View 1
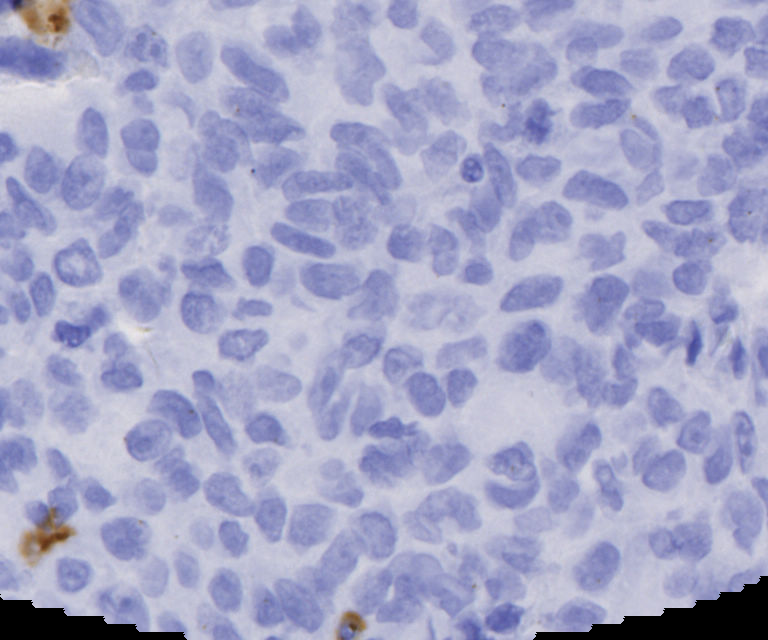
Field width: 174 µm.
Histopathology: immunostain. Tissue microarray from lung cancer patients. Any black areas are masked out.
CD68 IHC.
The field consists mainly of tumor tissue.
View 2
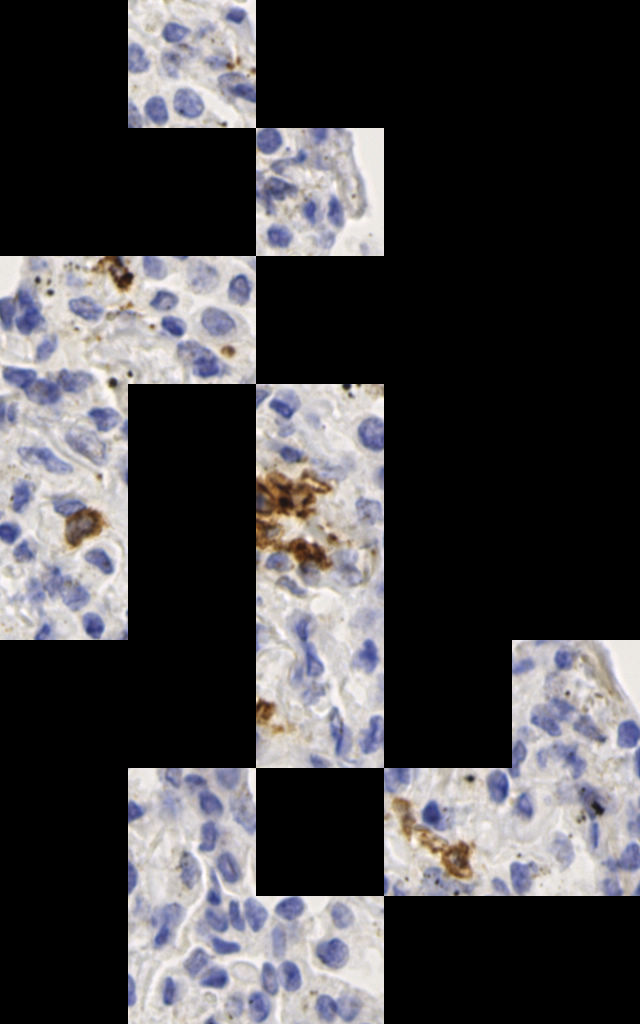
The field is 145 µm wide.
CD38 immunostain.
Predominantly alveoli.
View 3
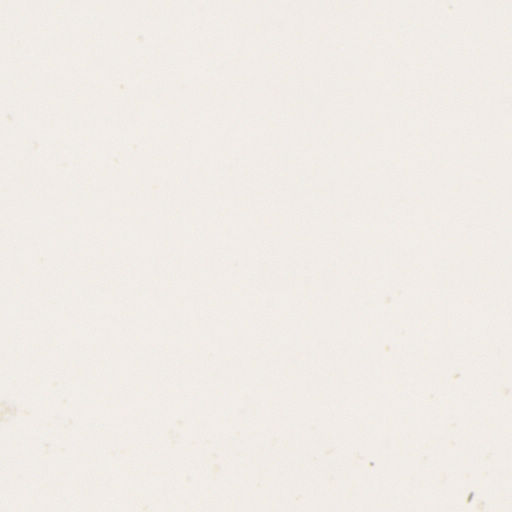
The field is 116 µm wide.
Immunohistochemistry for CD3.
Labeled "background".